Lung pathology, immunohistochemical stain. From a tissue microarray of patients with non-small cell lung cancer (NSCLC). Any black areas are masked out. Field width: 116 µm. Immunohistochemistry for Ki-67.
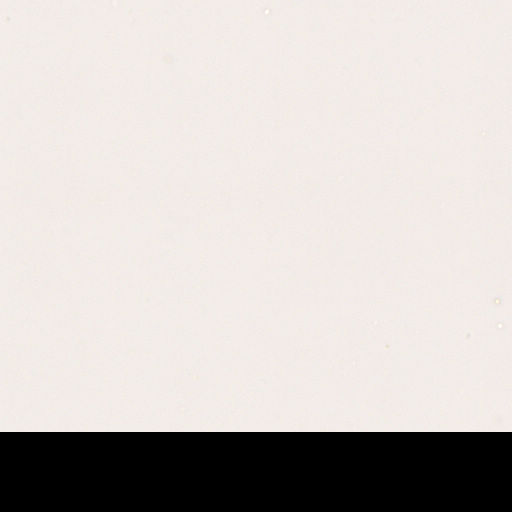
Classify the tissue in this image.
Background.